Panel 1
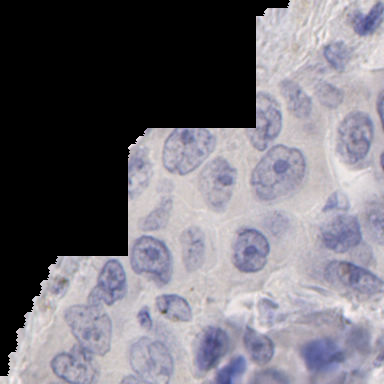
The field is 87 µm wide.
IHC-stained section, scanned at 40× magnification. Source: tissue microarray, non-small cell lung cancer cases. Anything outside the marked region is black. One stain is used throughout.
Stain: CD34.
Tissue type: tumor.
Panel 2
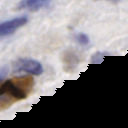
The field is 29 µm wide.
The field consists mainly of stromal tissue.
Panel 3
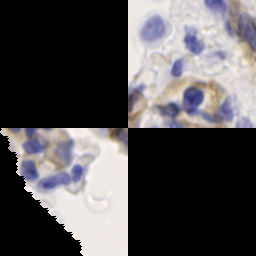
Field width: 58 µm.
This field shows alveoli.